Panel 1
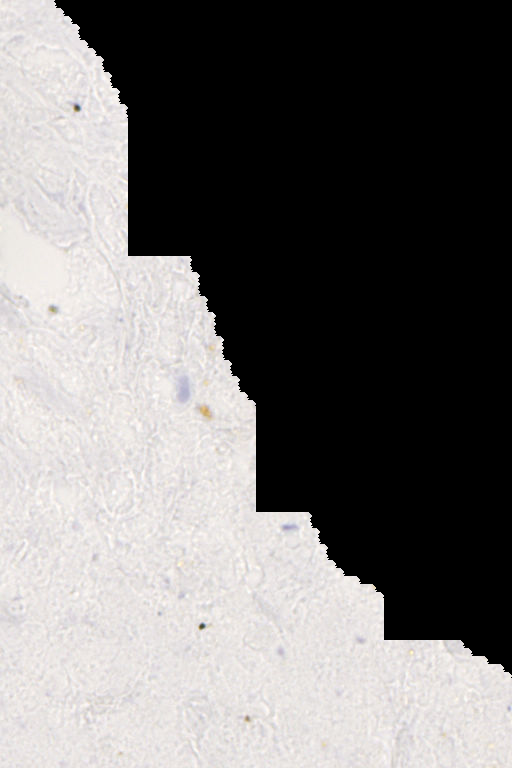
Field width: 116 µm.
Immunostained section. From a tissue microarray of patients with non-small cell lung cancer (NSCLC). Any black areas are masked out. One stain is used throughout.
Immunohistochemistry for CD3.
{"tissue": "necrosis"}
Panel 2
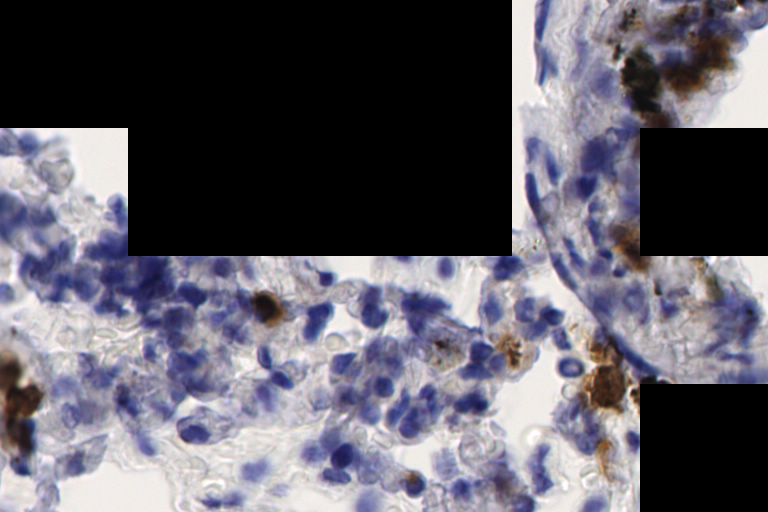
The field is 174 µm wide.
{"tissue": "alveoli"}
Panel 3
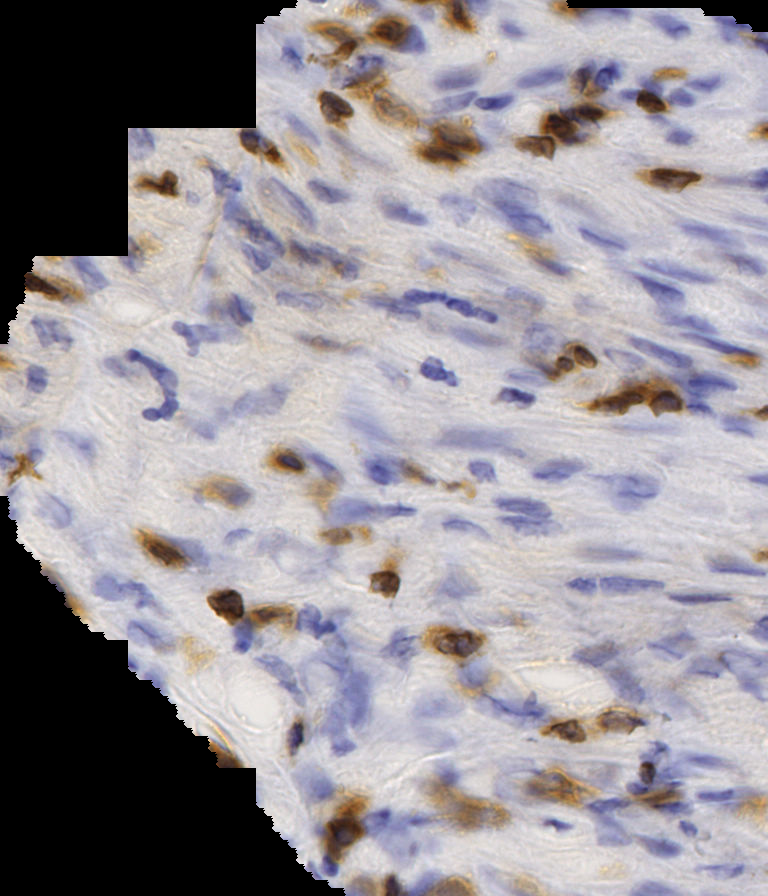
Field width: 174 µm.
{"tissue": "stroma"}
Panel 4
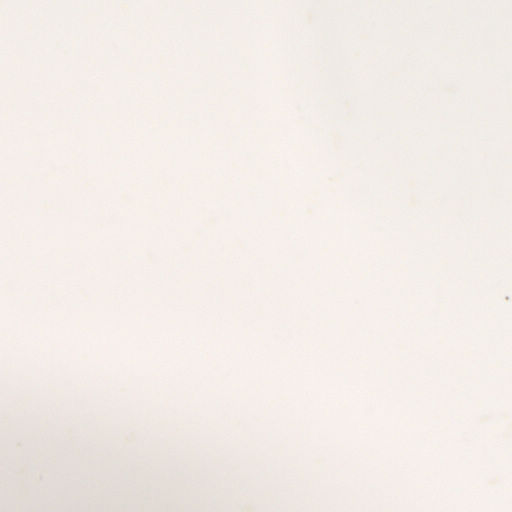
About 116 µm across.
{"tissue": "background"}